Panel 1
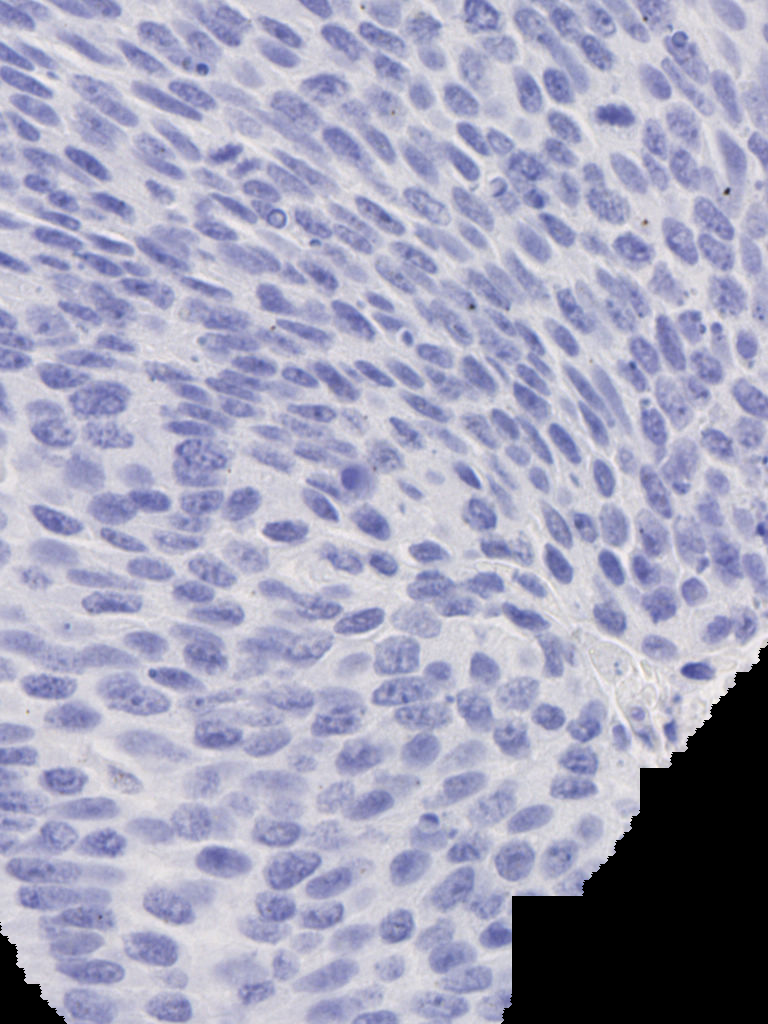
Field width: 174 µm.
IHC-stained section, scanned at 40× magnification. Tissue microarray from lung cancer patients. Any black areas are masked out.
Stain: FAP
Tissue: tumor
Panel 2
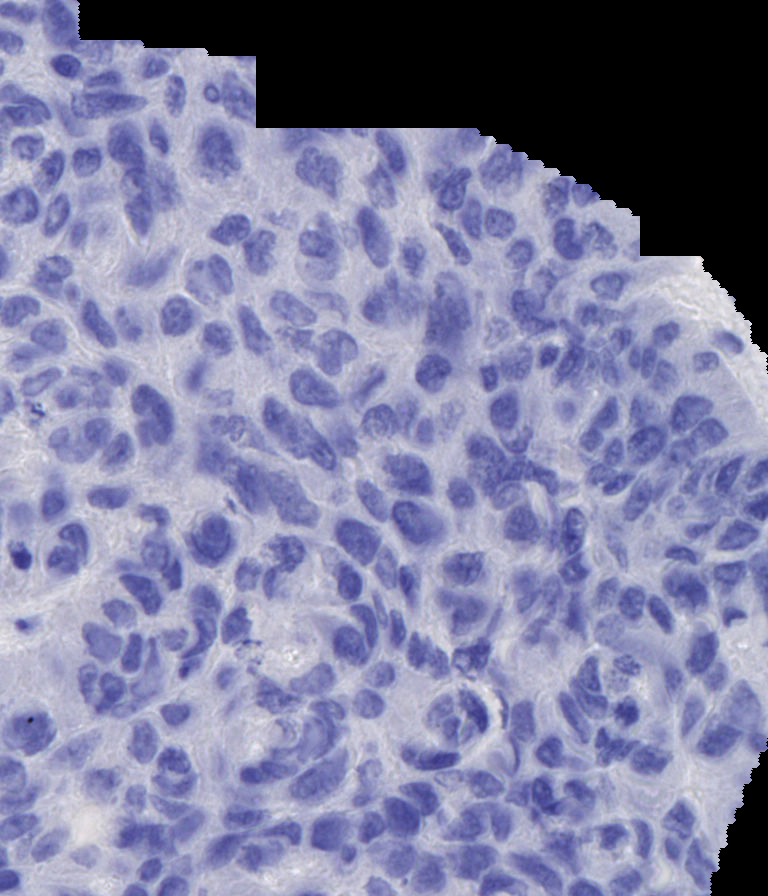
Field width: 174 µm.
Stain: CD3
Tissue: tumor
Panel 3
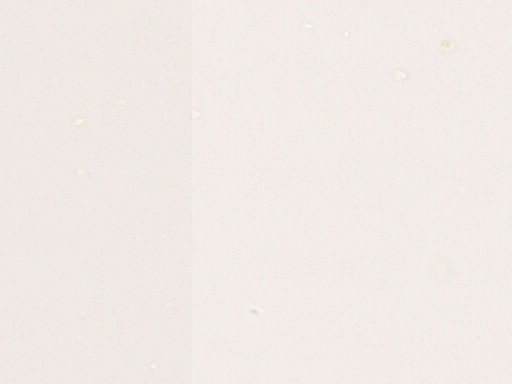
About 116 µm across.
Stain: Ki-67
Tissue: background